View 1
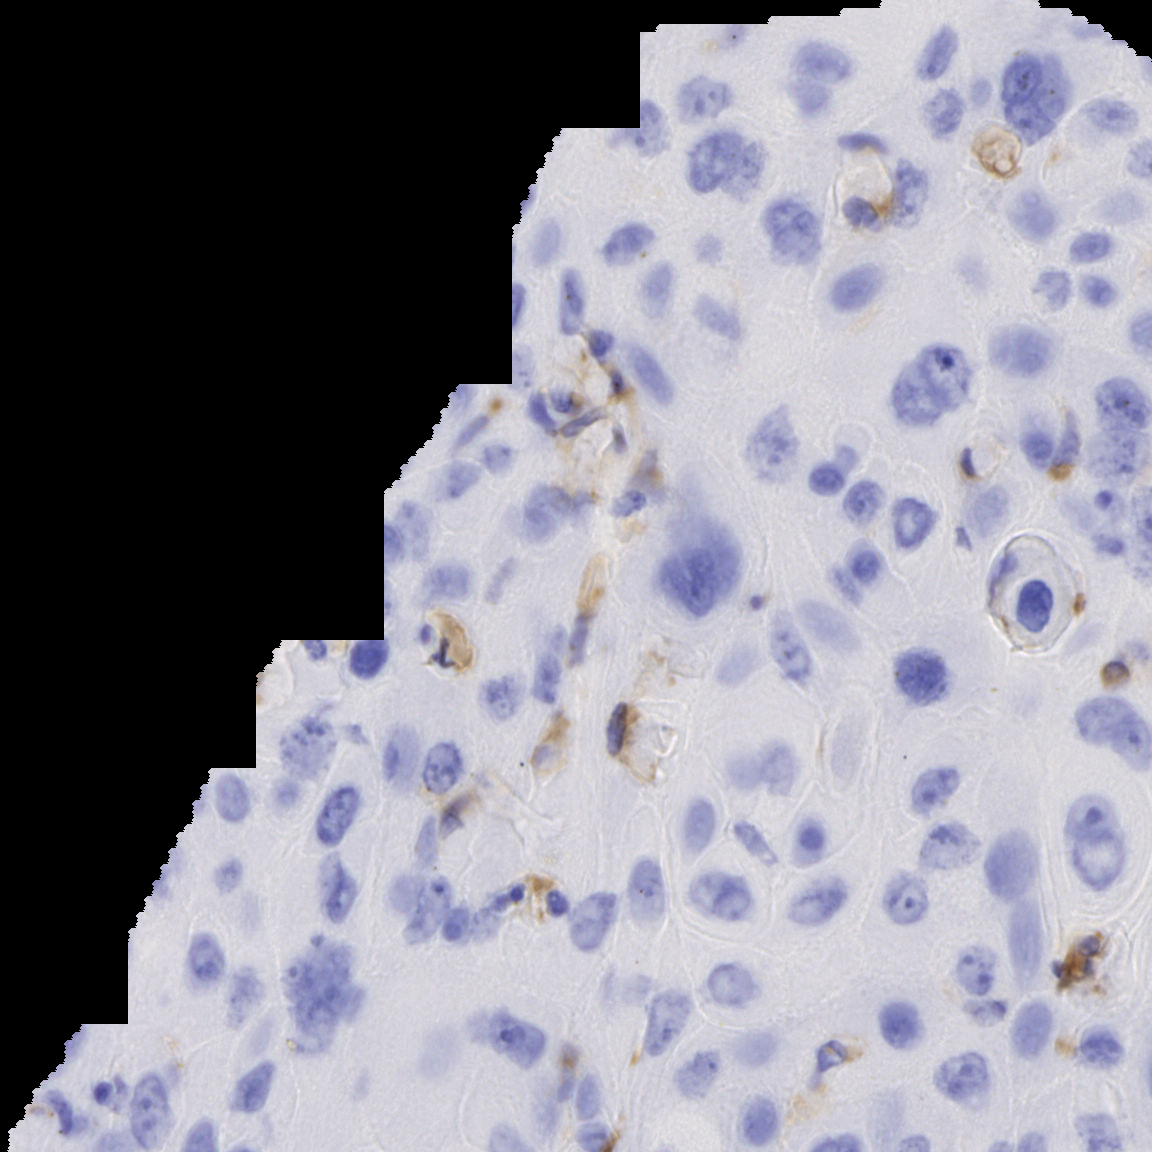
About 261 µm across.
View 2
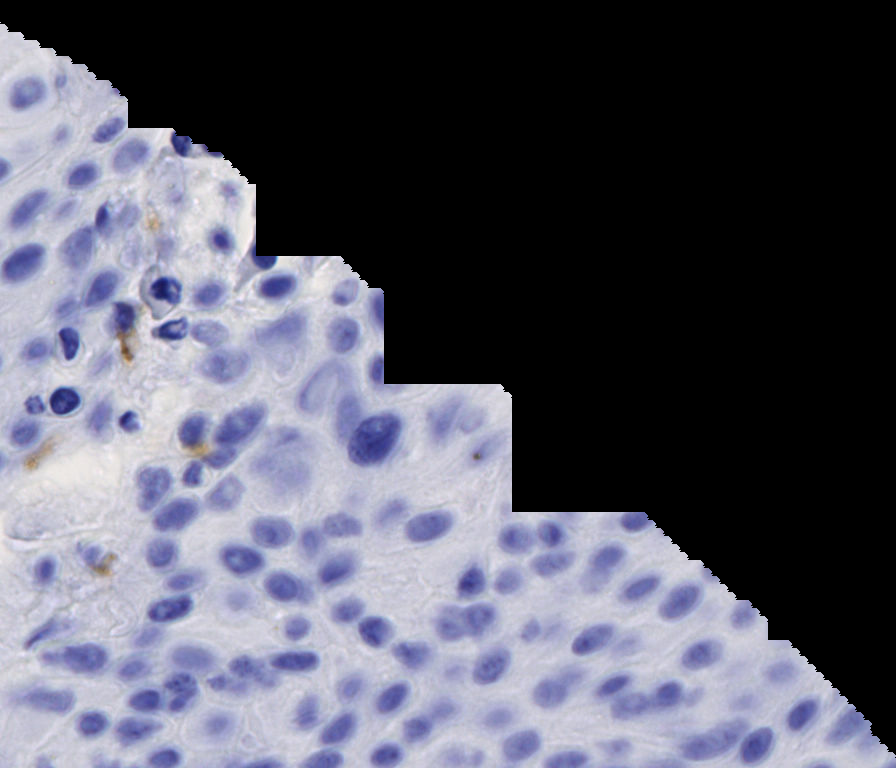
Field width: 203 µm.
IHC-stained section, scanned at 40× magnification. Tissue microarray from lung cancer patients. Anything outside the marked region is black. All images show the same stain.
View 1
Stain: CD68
Tissue: tumor
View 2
Tissue: tumor